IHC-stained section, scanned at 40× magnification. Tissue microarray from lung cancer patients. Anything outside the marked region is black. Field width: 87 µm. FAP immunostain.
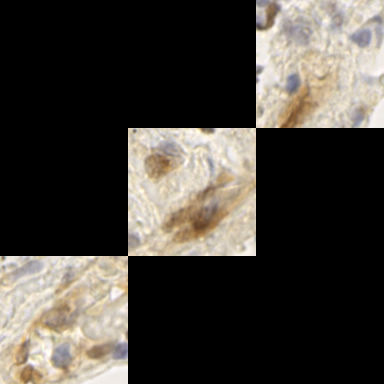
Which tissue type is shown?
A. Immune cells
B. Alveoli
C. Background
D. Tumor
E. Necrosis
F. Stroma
B. Alveoli